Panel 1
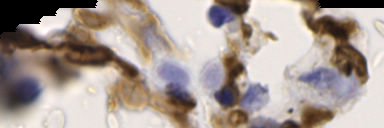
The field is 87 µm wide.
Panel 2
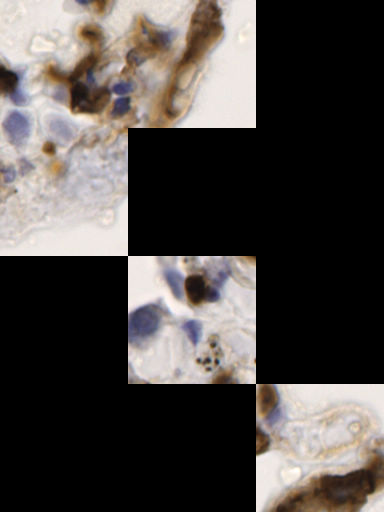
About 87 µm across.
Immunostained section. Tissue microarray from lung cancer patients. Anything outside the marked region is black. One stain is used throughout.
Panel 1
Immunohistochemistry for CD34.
{"tissue": "alveoli"}
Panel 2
{"tissue": "alveoli"}